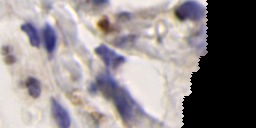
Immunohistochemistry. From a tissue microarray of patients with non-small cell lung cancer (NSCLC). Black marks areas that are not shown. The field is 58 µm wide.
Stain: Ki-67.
The region was marked as alveoli.